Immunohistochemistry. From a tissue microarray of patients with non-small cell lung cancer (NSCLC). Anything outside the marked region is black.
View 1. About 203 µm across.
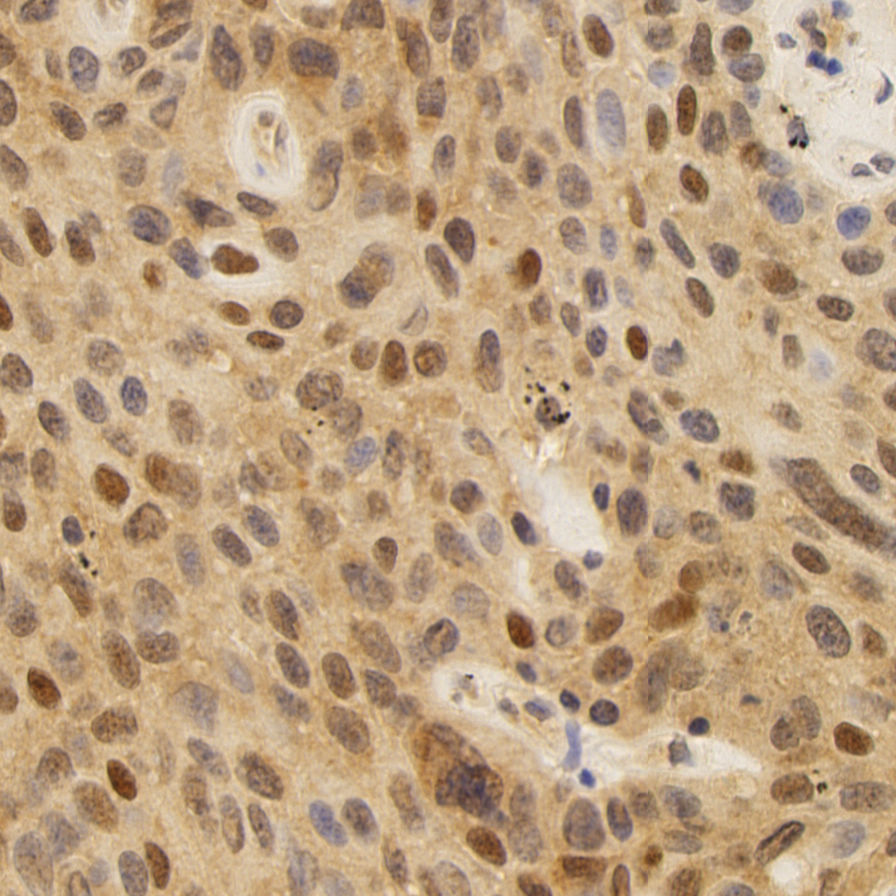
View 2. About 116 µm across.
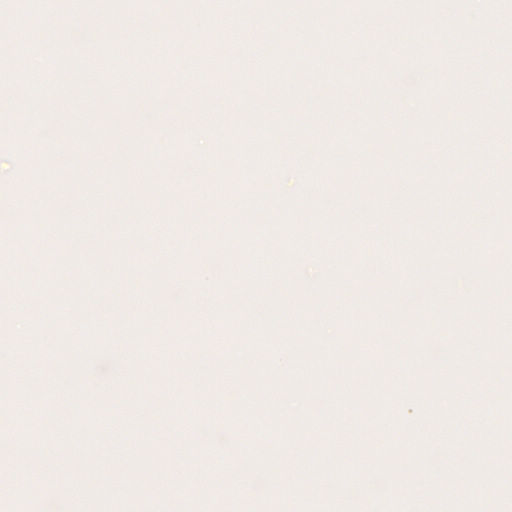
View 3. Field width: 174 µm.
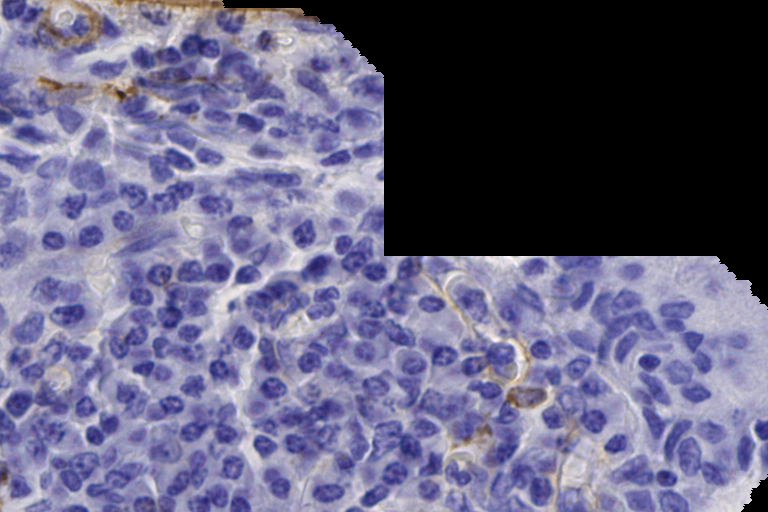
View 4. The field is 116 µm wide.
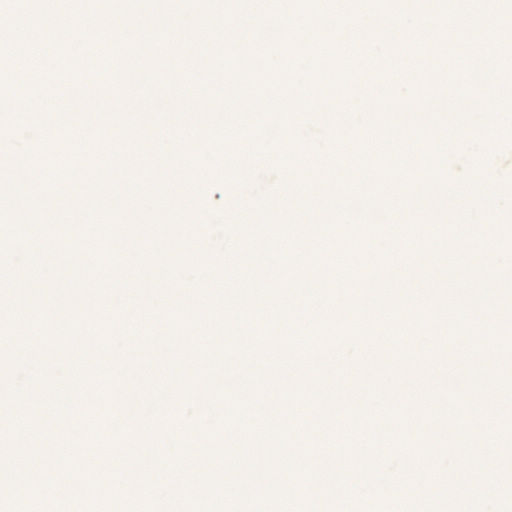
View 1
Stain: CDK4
Tissue: tumor
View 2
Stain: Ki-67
Tissue: background
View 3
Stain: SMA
Tissue: tumor
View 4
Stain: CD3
Tissue: background